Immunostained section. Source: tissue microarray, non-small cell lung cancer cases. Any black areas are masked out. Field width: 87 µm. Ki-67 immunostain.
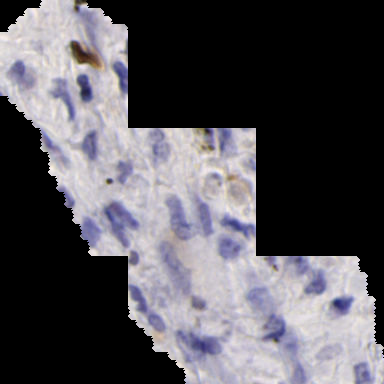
{"tissue": "stroma"}